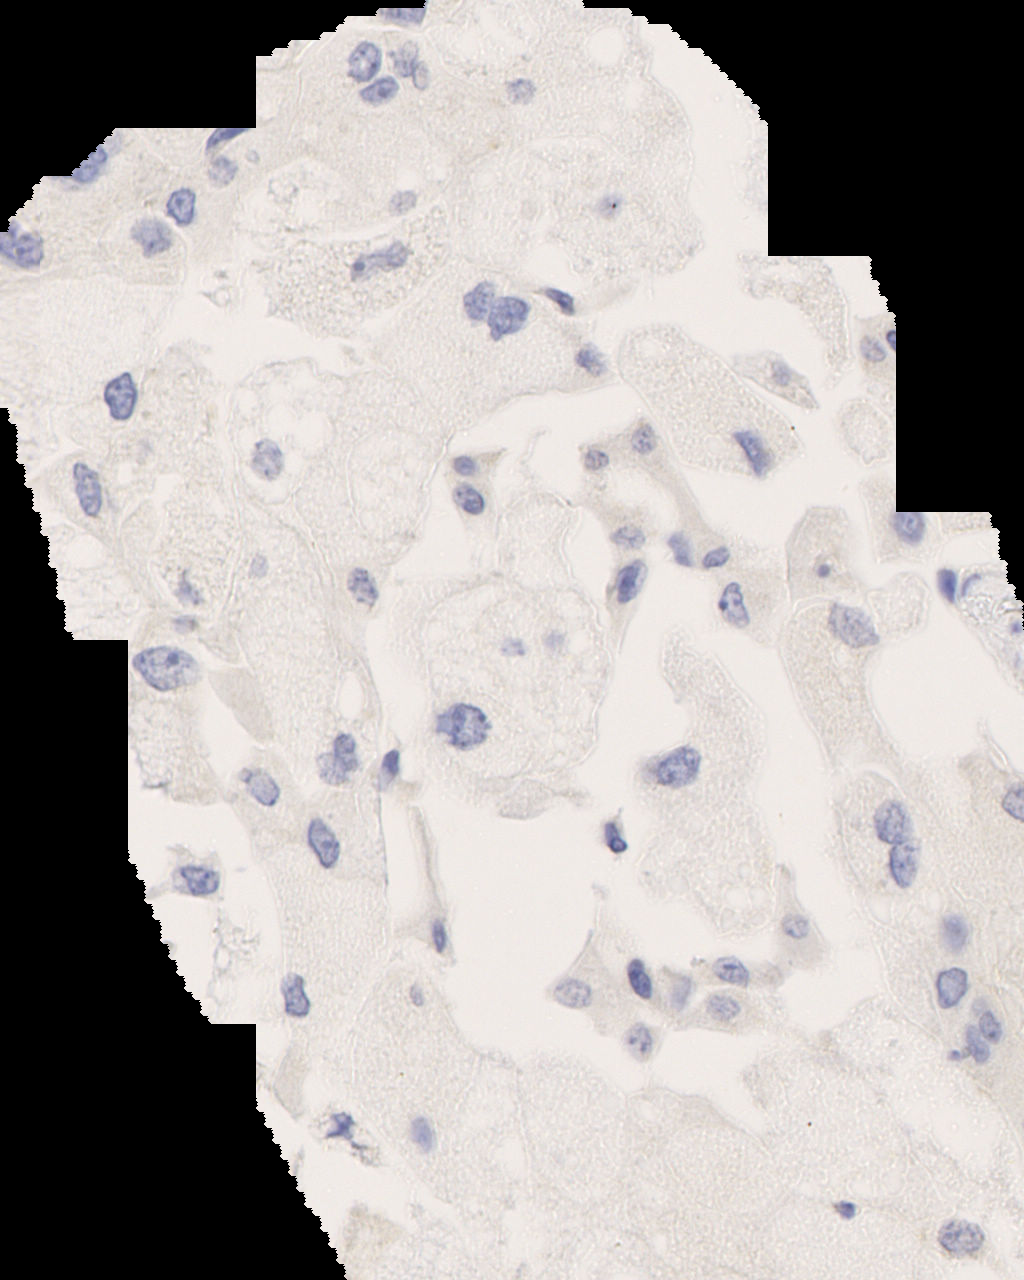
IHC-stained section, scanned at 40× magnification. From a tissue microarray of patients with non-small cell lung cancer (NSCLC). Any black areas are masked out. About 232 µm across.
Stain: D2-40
Tissue: tumor